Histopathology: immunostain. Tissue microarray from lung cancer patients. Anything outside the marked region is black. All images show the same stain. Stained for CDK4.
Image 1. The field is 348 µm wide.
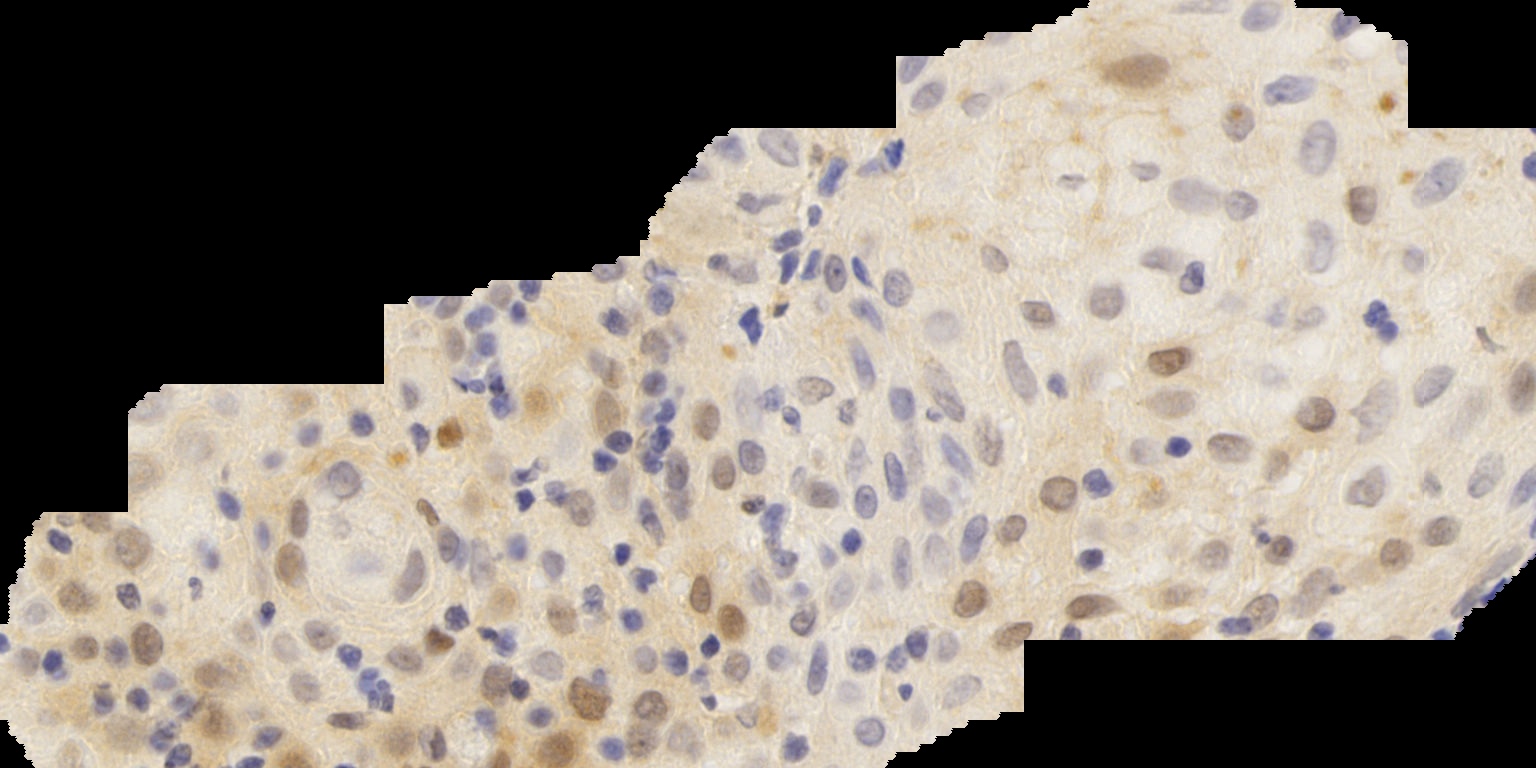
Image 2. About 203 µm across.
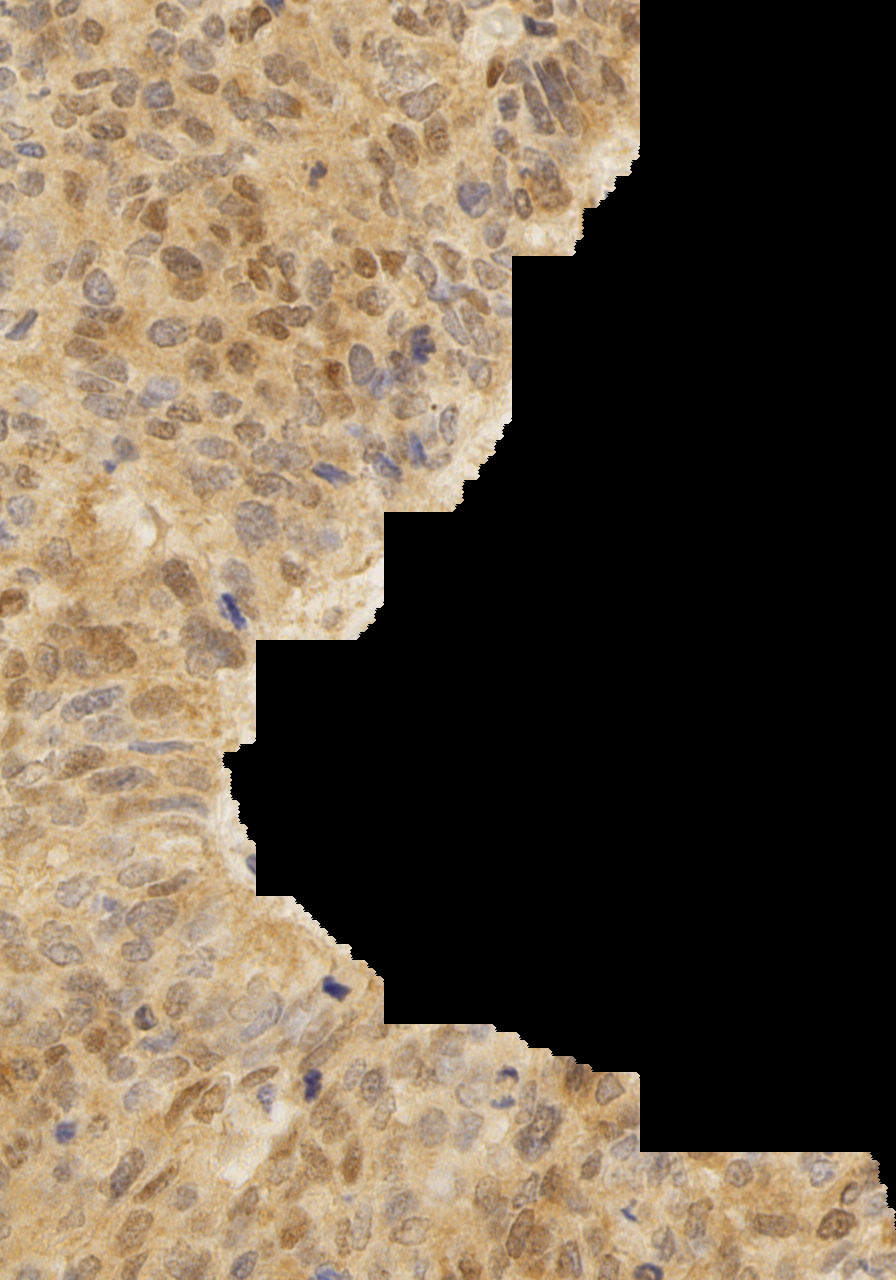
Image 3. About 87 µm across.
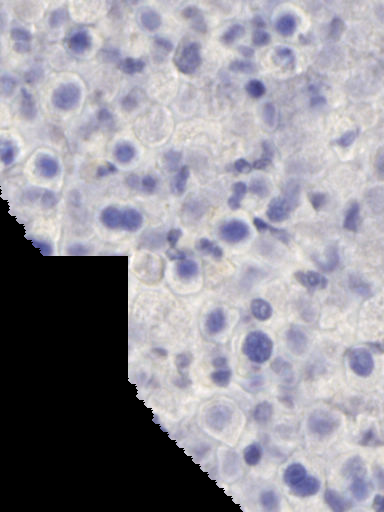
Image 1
Tissue type: tumor.
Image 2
Tumor.
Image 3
Predominantly necrotic tissue.